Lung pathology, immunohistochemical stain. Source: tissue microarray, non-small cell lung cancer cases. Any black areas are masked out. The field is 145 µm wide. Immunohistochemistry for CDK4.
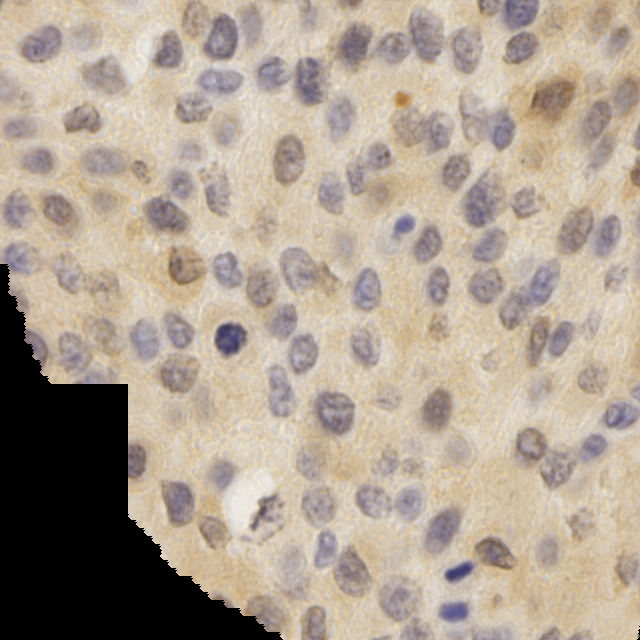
Tissue: tumor